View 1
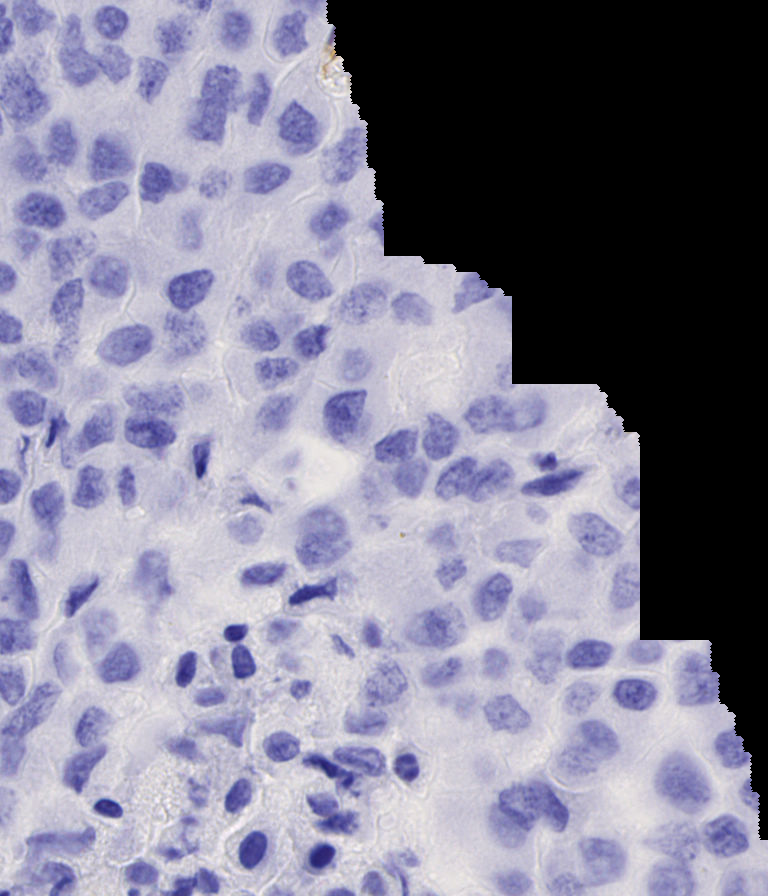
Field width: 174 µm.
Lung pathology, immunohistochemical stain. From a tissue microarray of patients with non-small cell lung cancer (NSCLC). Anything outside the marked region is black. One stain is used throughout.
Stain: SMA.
Tumor.
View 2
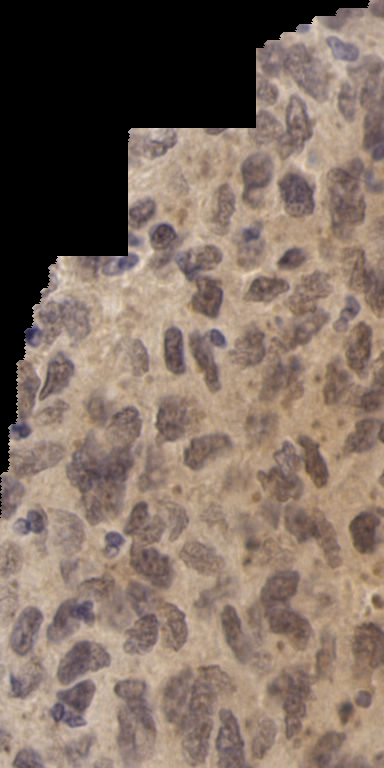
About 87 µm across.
Predominantly tumor.
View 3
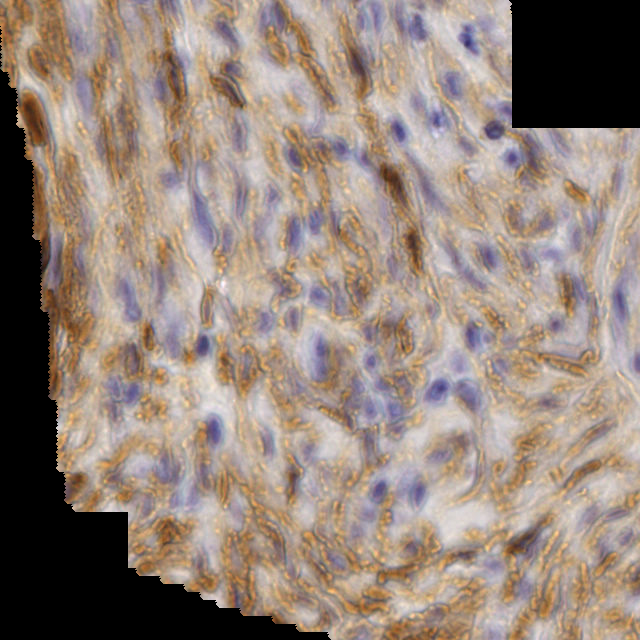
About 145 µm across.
This field shows stromal tissue.
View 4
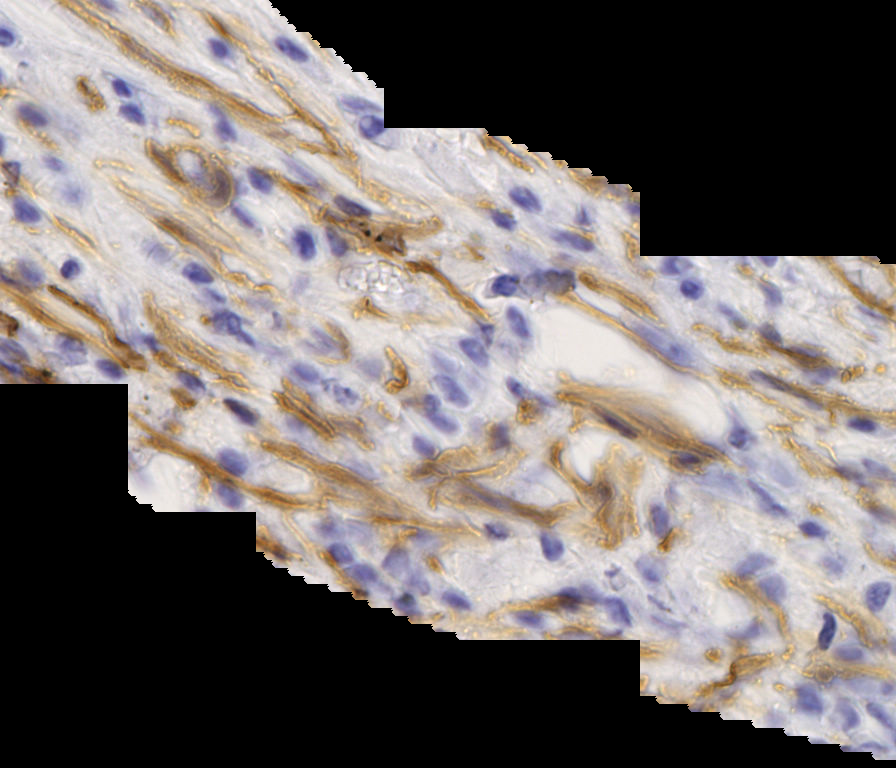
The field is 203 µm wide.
Tissue type: stromal tissue.
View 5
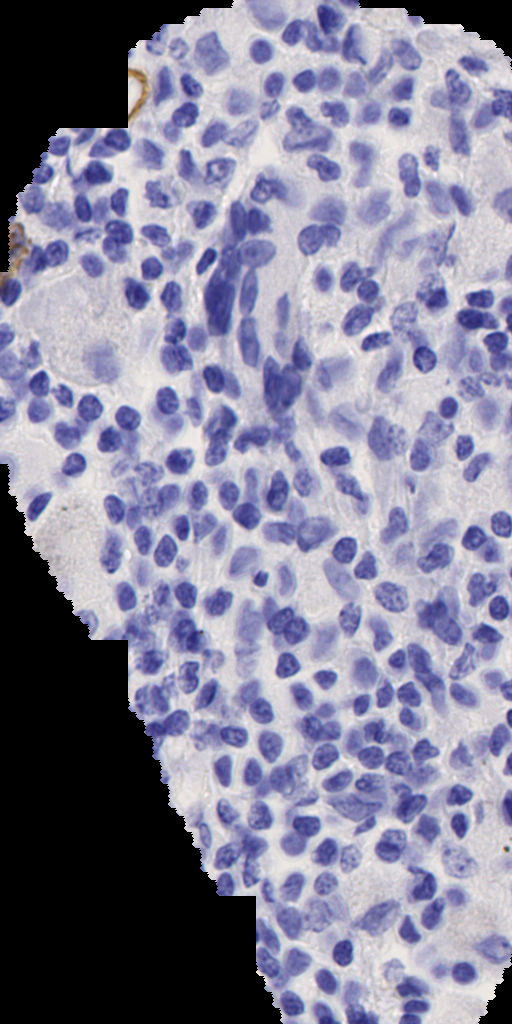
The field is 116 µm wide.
Immune cells.